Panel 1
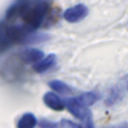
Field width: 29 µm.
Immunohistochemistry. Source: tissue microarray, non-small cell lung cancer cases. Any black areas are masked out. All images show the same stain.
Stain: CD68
Tissue: alveoli
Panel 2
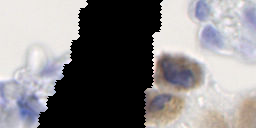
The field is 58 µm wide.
Tissue: alveoli
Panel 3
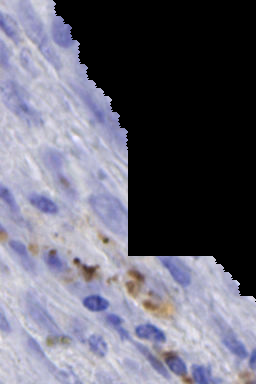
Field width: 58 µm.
Tissue: stroma
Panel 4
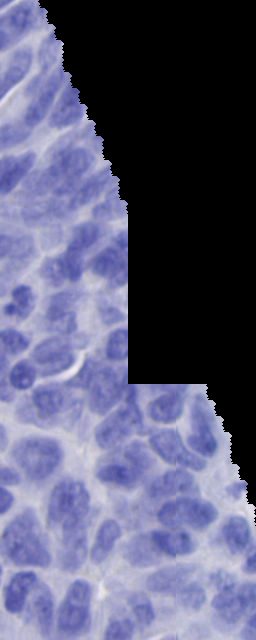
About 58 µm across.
Tissue: tumor